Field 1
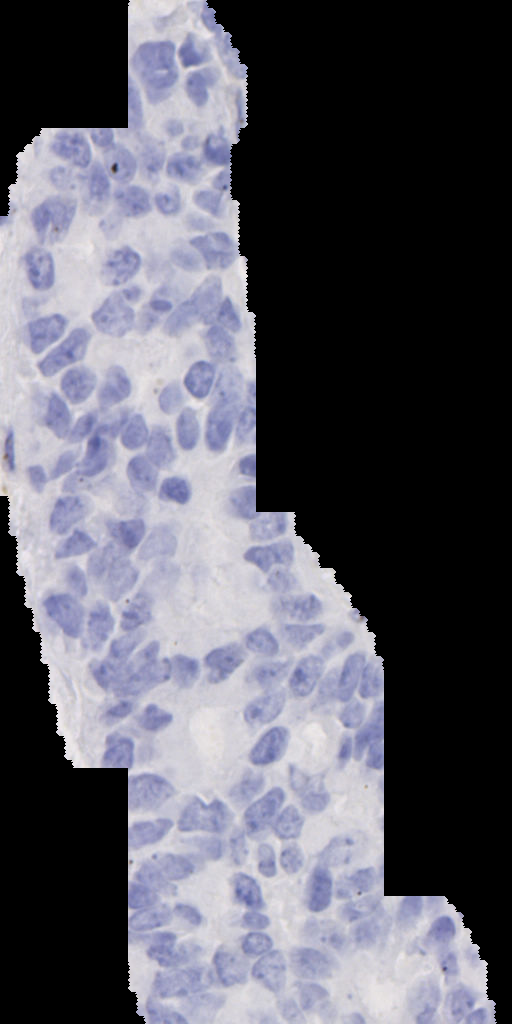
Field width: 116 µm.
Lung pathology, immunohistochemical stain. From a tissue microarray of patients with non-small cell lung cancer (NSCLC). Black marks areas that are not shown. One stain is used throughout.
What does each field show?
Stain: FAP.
Tumor.
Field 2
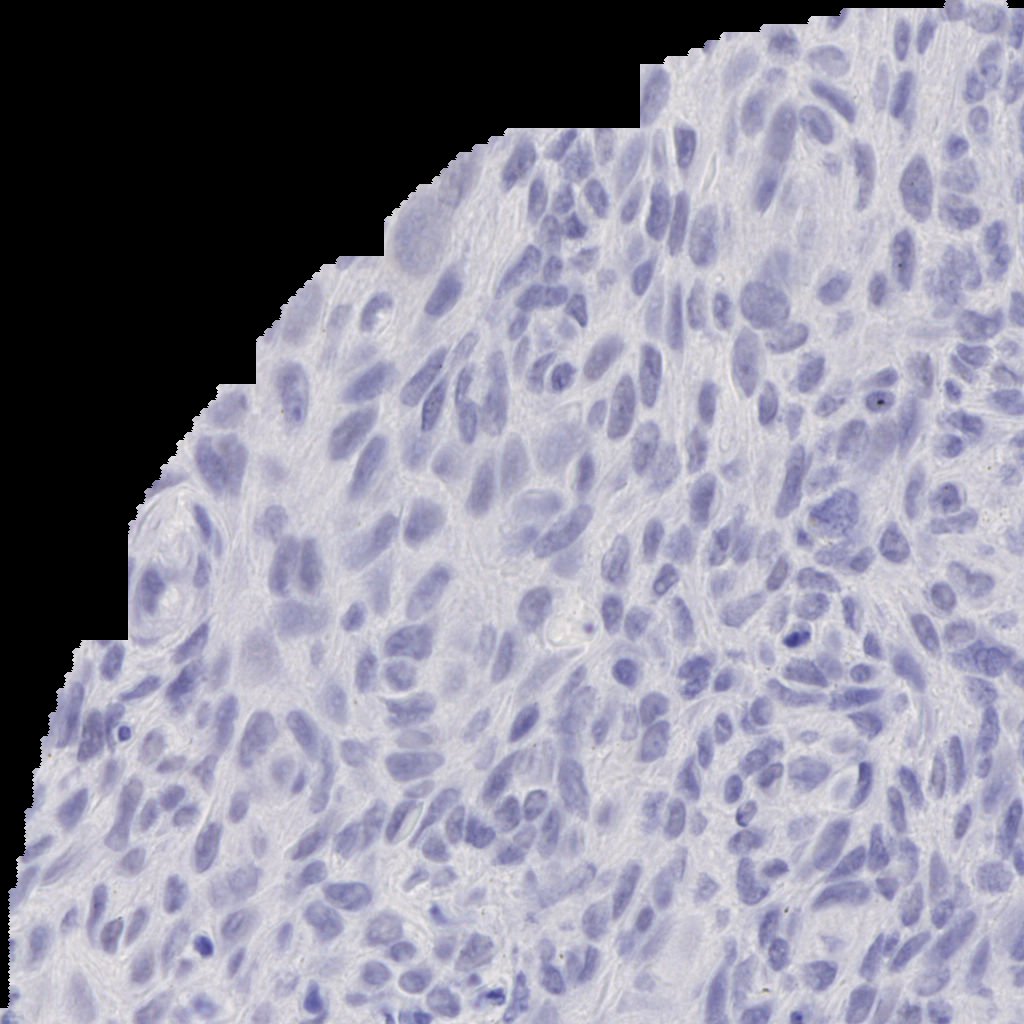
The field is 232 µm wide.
Tumor.
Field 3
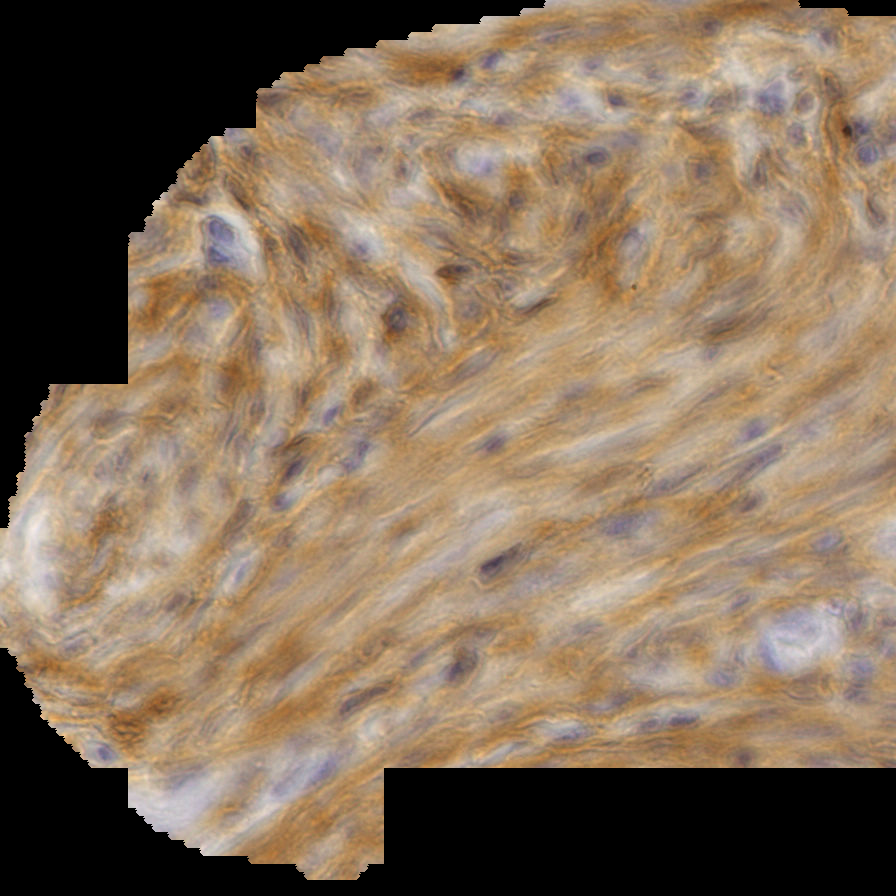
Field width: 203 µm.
Stroma.